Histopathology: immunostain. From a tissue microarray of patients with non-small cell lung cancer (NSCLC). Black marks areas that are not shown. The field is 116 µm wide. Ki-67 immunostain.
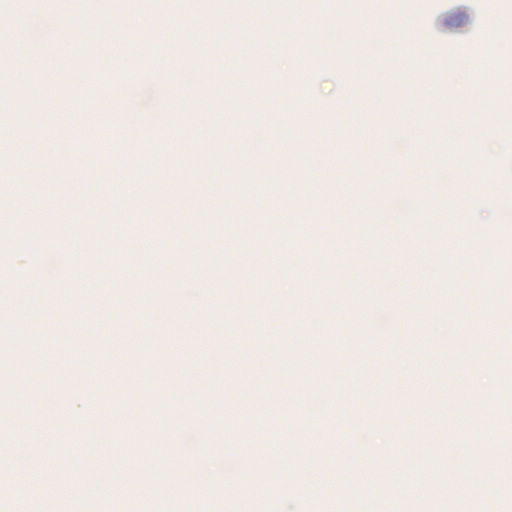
Tissue: background